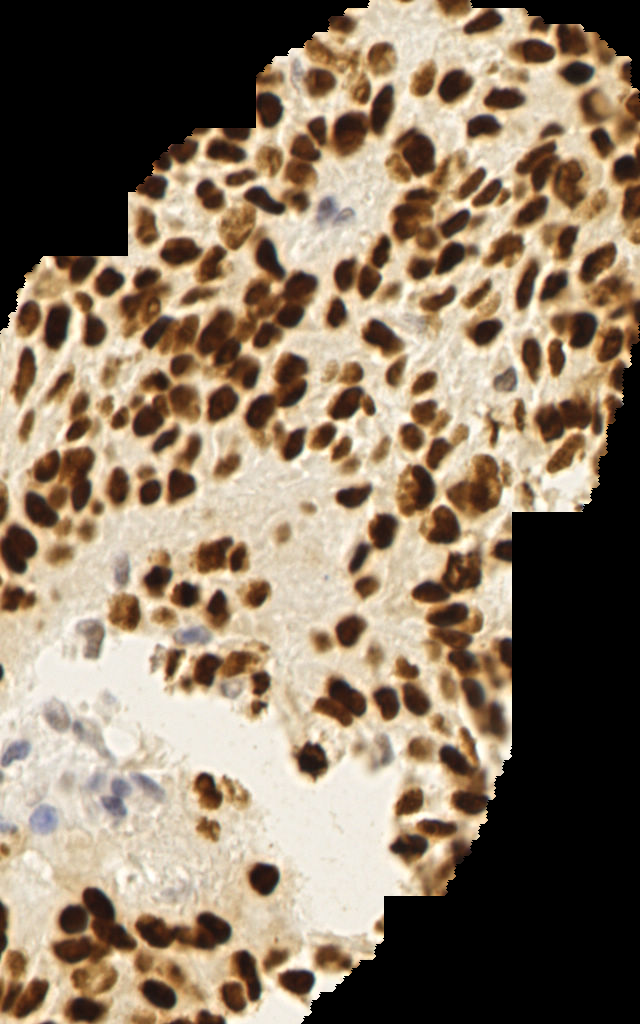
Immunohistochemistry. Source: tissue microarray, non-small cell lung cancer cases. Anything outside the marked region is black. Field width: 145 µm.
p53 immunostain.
{"tissue": "tumor"}